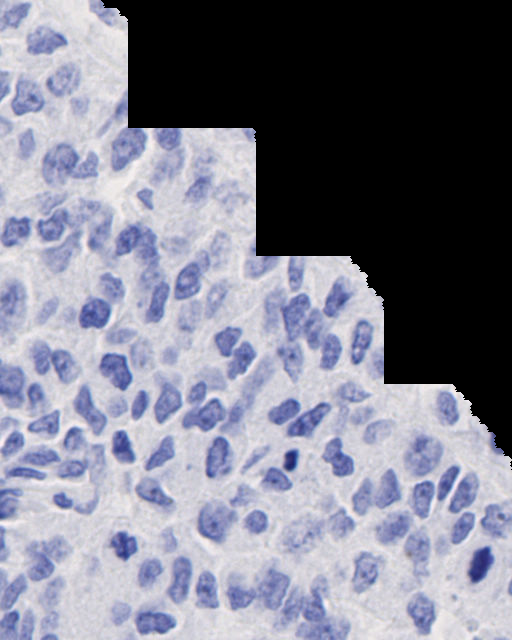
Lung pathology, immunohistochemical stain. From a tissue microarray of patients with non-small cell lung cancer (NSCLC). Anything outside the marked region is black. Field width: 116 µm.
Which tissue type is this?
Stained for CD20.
Tumor tissue.